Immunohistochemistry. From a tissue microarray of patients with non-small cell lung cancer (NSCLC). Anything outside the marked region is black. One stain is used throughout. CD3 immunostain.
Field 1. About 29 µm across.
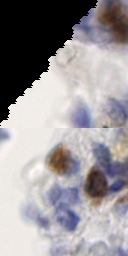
This field shows alveoli.
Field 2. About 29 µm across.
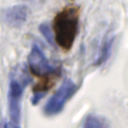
Tissue type: alveoli.